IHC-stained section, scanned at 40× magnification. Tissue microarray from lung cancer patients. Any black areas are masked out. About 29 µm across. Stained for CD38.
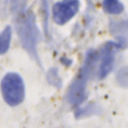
The field consists mainly of alveolar tissue.